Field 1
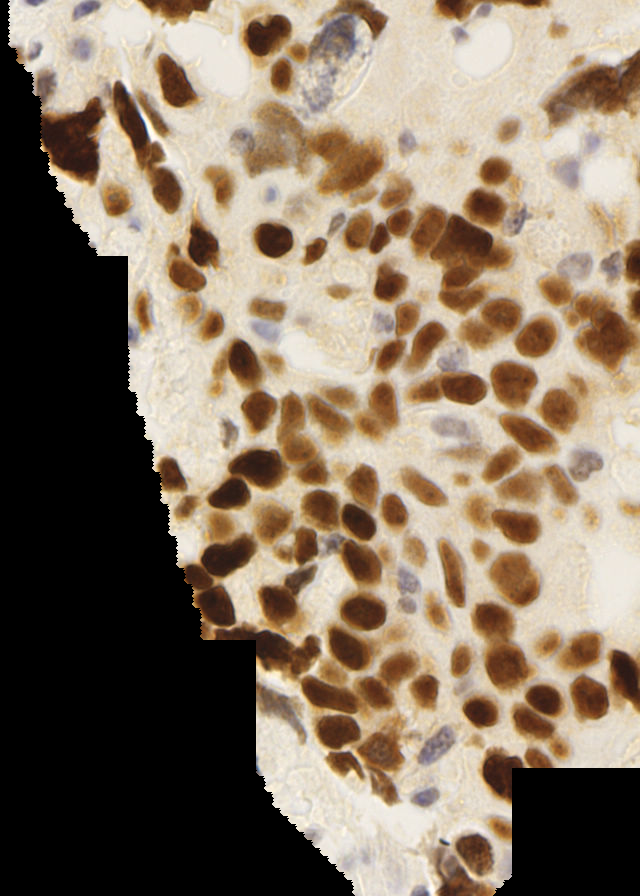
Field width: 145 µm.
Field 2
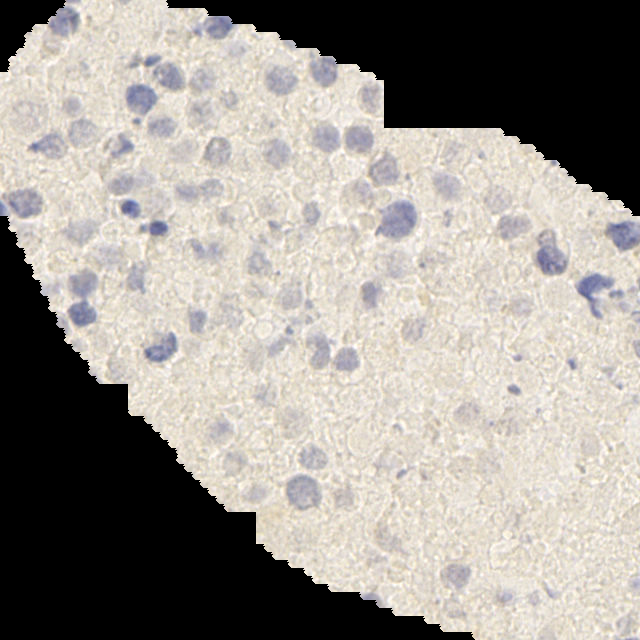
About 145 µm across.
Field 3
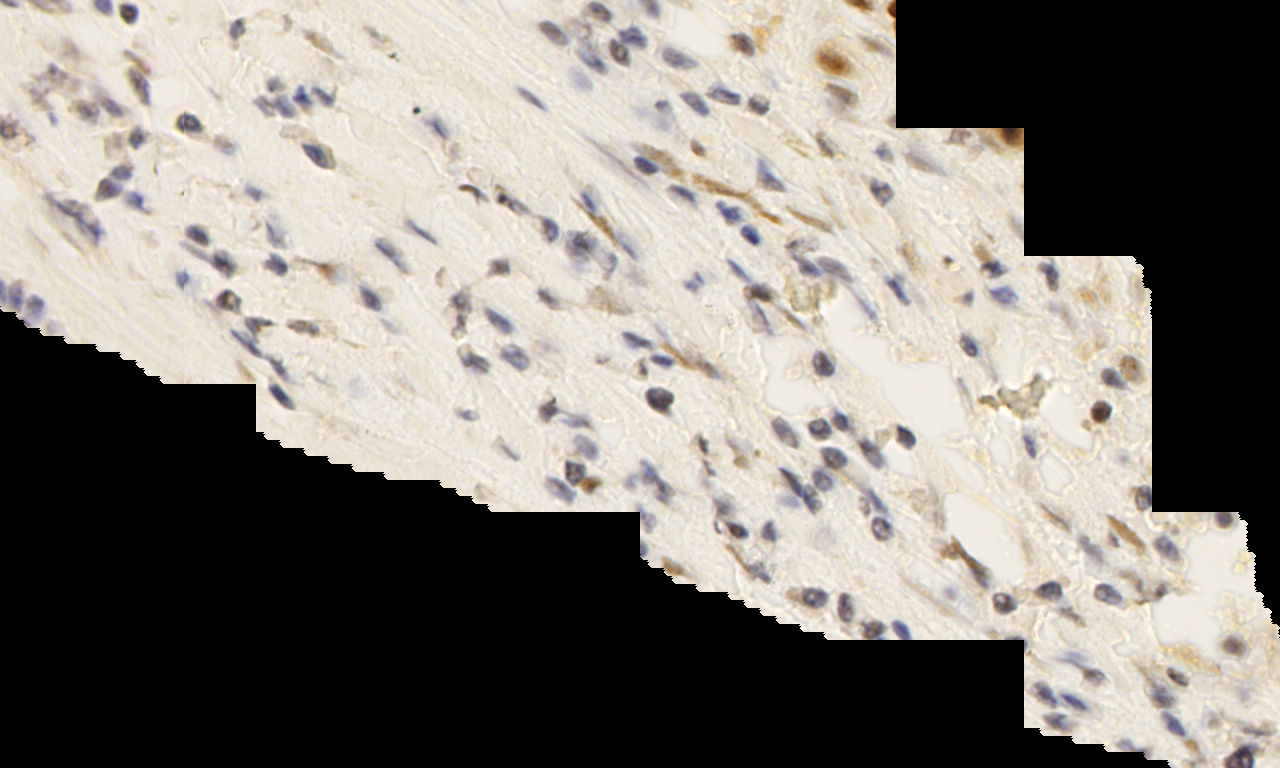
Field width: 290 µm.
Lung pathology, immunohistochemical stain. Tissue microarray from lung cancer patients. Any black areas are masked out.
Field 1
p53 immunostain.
Tumor tissue.
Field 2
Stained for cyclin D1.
Tissue type: necrotic tissue.
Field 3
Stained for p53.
Stroma.